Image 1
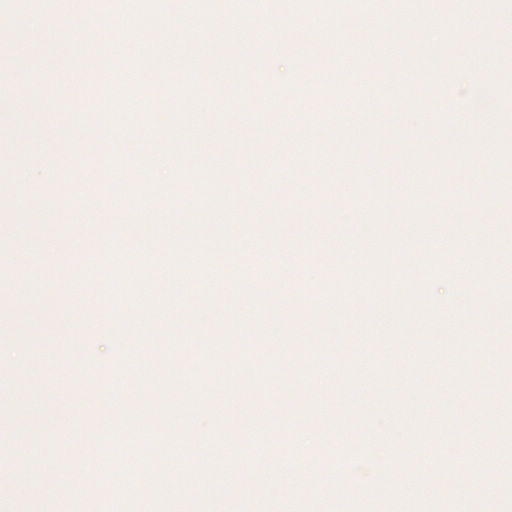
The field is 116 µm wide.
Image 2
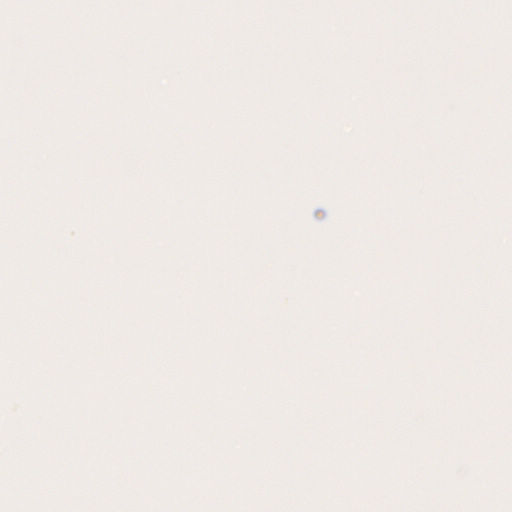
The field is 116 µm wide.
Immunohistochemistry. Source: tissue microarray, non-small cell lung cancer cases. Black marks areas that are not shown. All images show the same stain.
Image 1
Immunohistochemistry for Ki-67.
Labeled "background".
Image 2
Background.